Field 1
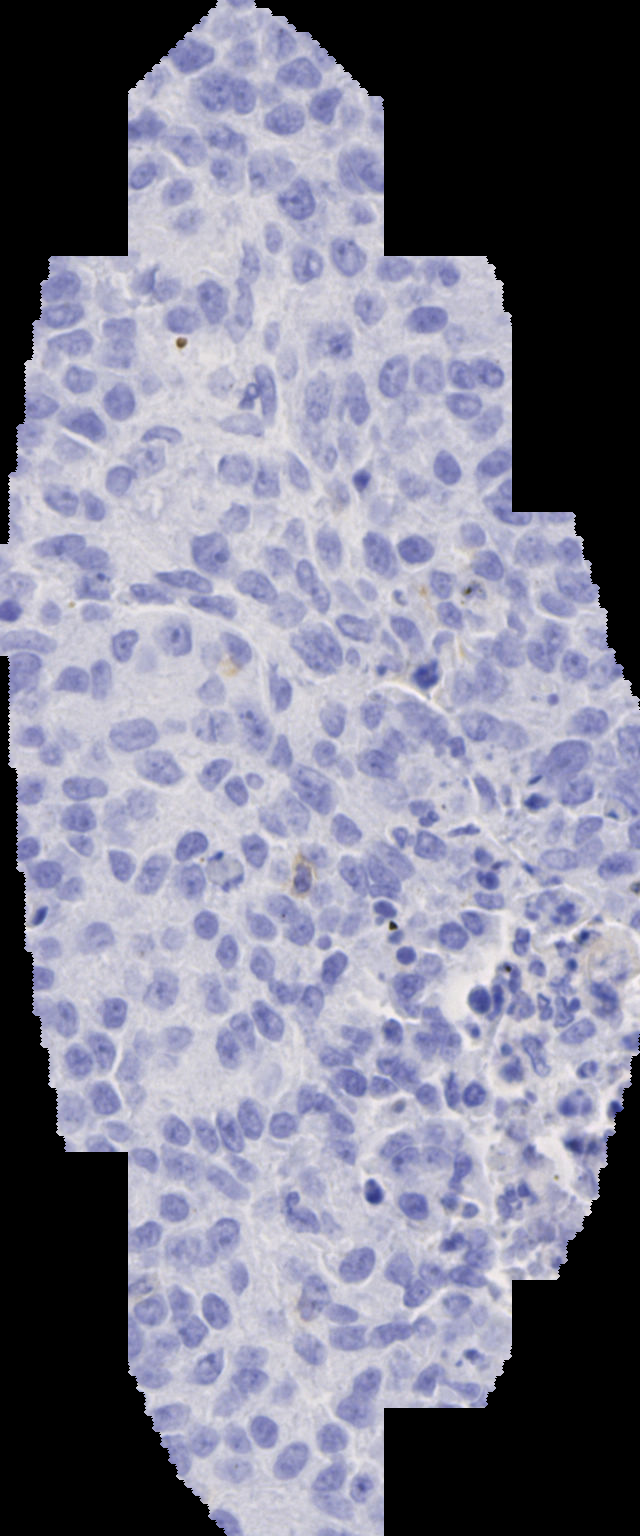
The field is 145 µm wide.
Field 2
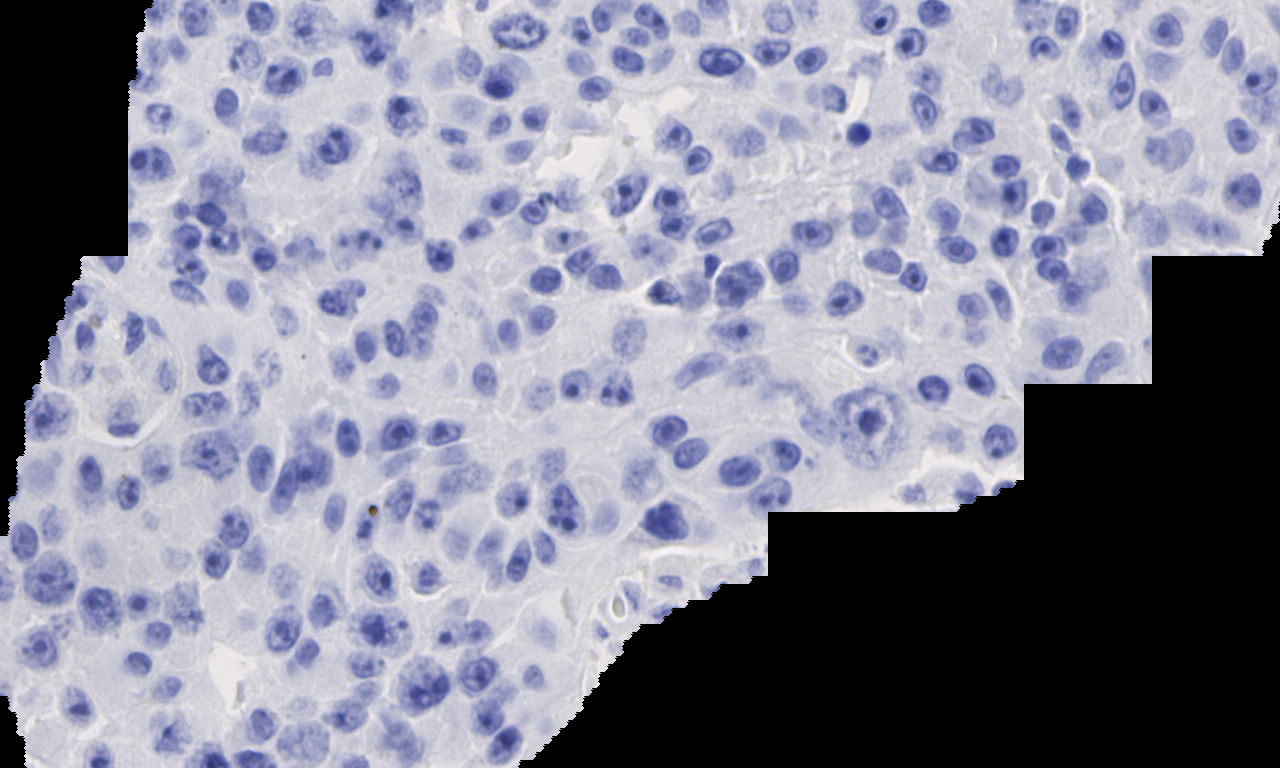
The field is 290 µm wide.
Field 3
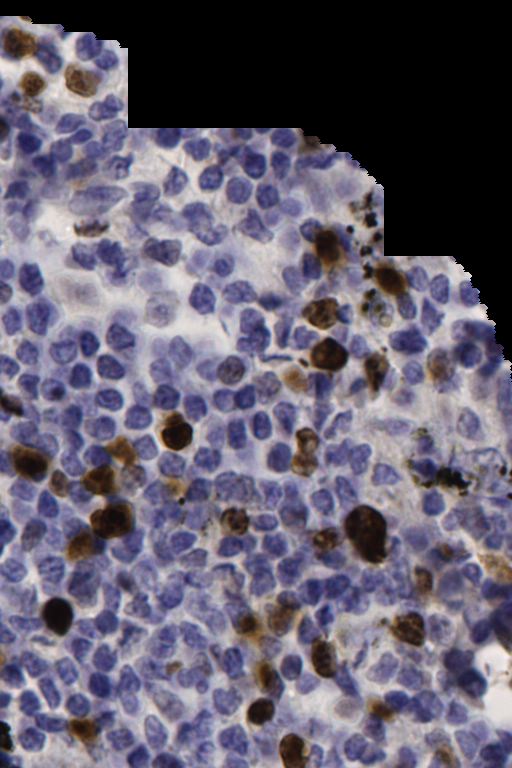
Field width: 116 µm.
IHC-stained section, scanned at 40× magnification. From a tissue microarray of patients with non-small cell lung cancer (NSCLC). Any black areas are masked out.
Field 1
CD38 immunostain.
{"tissue": "tumor"}
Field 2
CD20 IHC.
{"tissue": "tumor"}
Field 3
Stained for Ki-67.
{"tissue": "immune cells"}